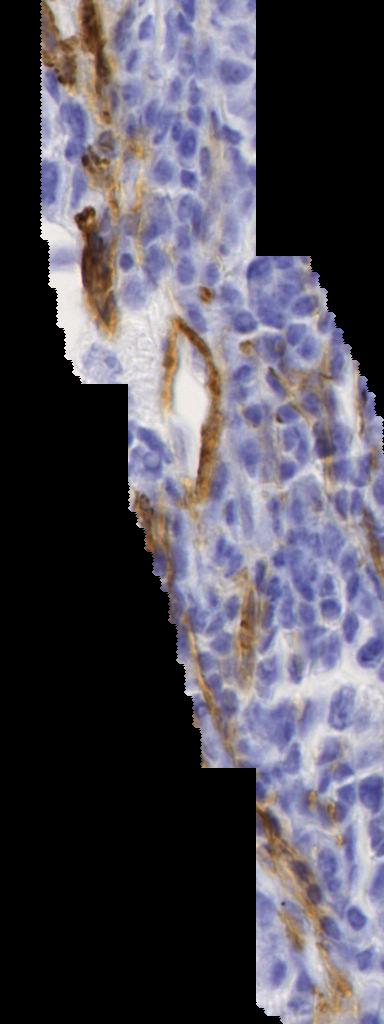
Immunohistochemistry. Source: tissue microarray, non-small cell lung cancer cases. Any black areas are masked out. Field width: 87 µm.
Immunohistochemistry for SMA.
Immune cells.